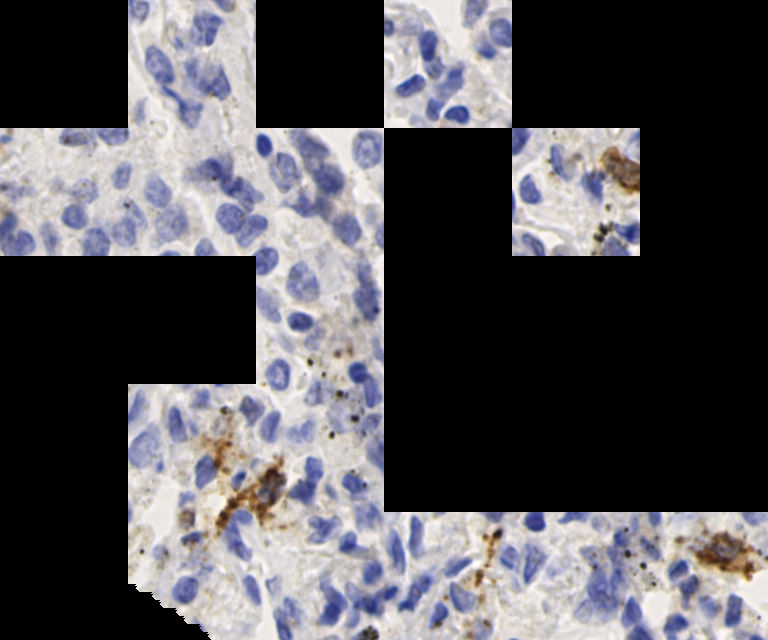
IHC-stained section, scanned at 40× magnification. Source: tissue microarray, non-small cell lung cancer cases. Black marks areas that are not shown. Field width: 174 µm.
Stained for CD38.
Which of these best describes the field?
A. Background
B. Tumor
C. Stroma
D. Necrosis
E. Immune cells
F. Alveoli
F. Alveoli